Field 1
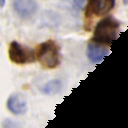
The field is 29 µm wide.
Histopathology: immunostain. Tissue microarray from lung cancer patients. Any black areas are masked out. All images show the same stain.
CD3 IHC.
The region was marked as alveoli.
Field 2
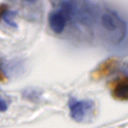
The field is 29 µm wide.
Predominantly alveoli.